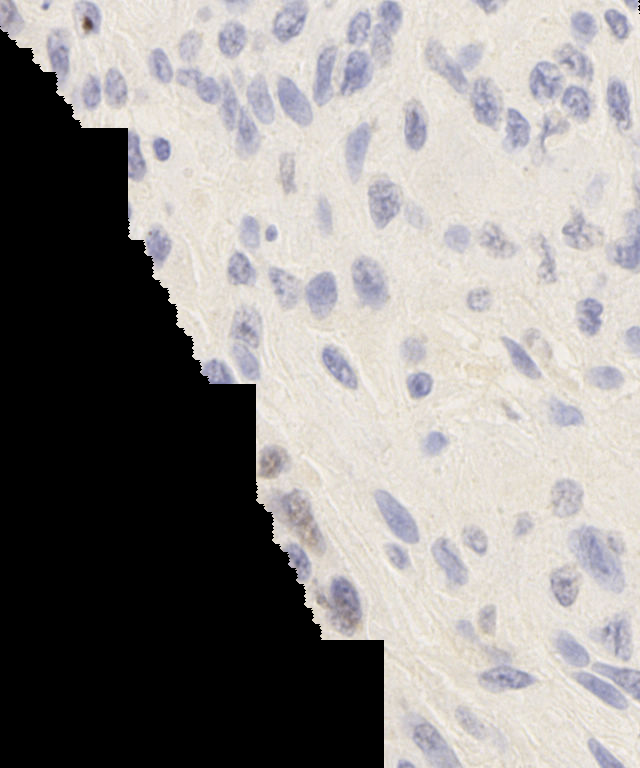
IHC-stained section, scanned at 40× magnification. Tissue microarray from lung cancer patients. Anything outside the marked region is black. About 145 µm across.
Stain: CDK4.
The field consists mainly of tumor.